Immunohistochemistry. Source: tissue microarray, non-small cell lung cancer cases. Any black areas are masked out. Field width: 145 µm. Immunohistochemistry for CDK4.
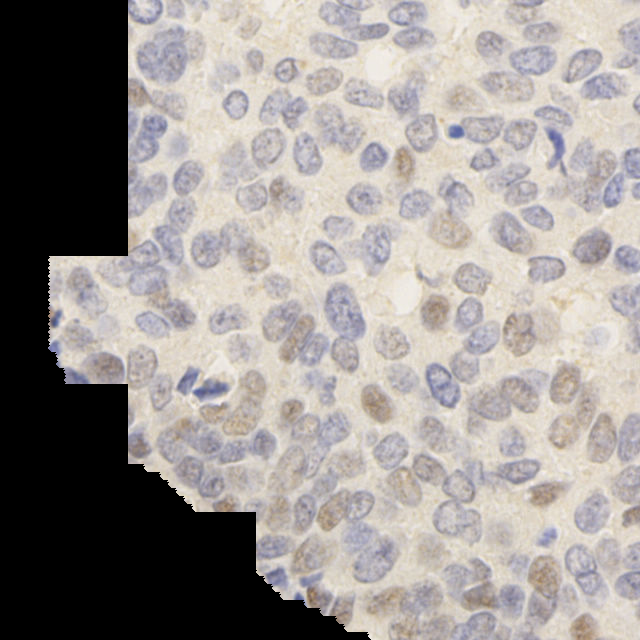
{"tissue": "tumor"}